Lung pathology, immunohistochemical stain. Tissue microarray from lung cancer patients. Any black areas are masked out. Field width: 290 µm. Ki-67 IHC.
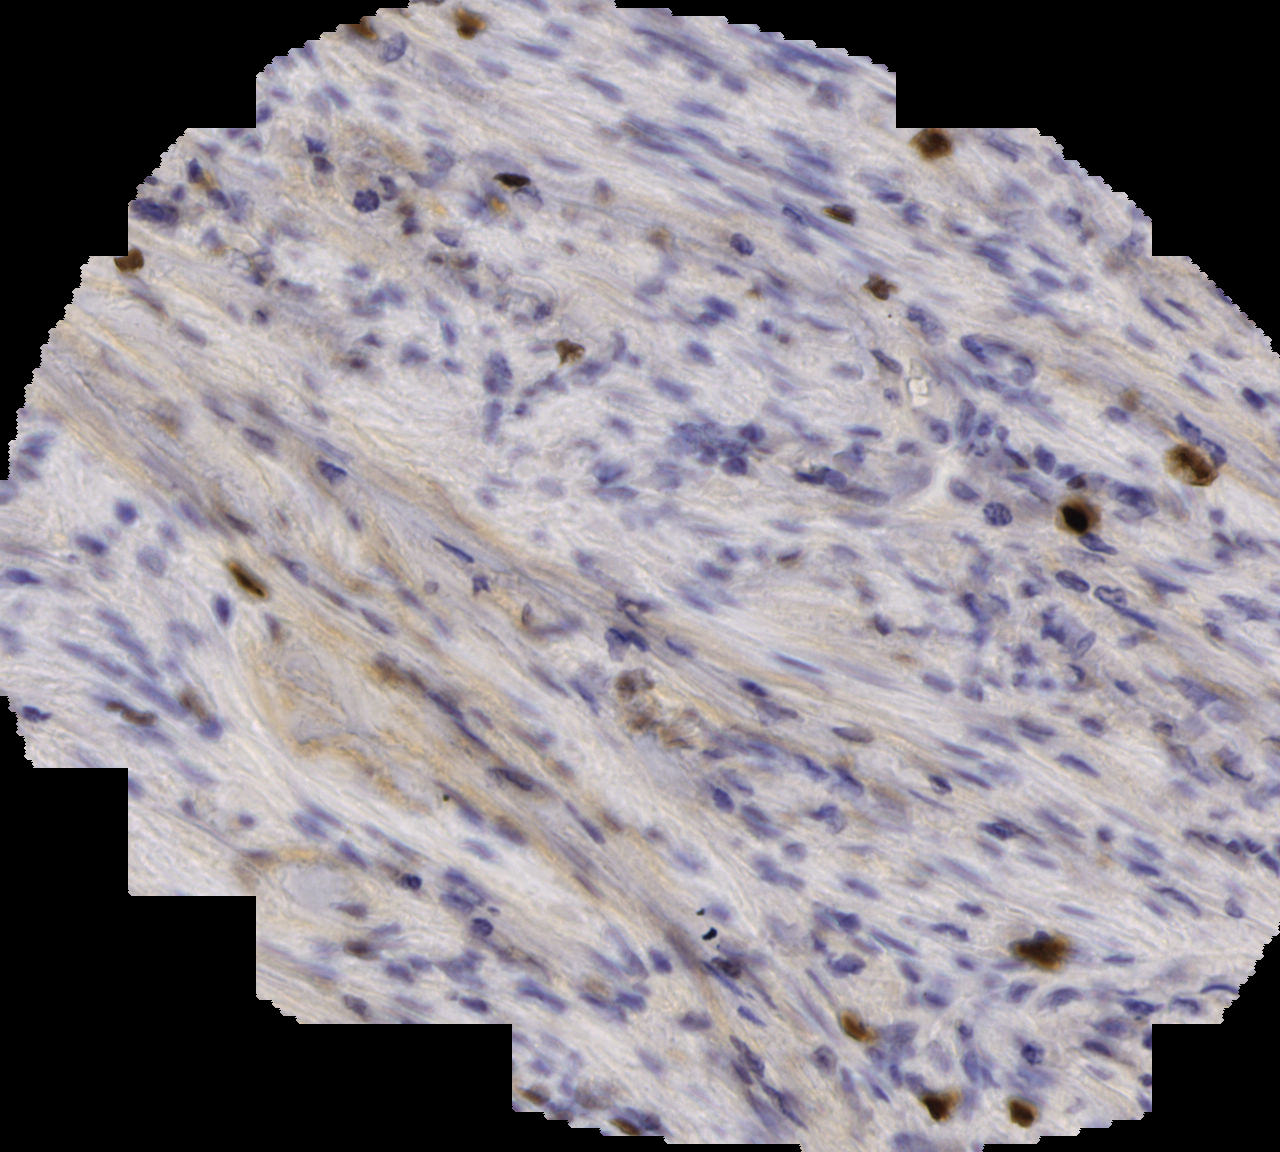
Tissue: stroma